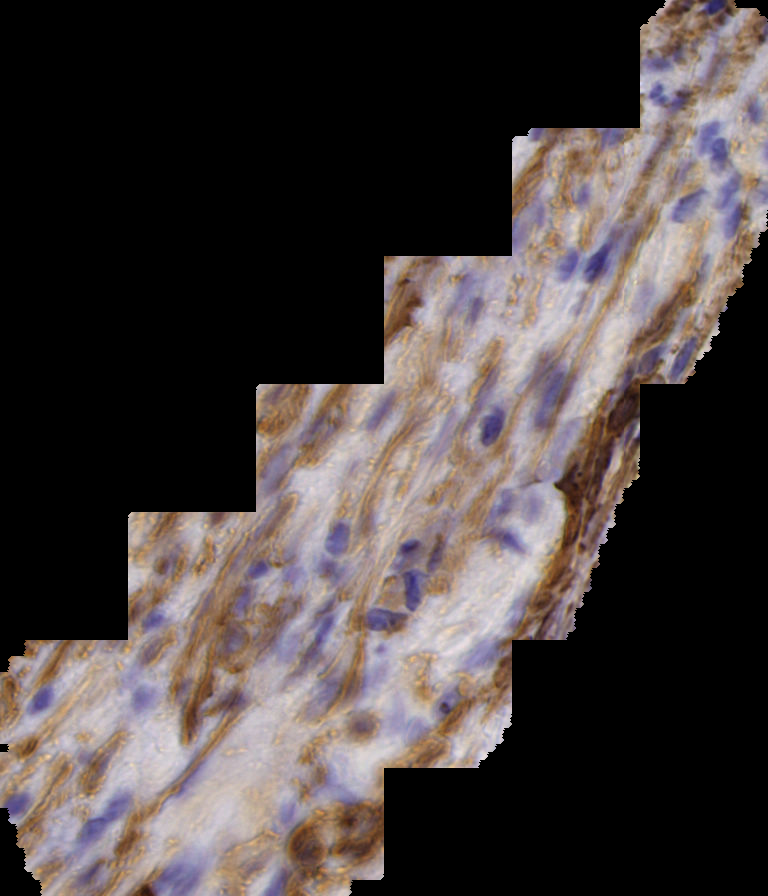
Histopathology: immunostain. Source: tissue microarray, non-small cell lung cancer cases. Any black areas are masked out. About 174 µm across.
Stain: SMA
Tissue: stroma